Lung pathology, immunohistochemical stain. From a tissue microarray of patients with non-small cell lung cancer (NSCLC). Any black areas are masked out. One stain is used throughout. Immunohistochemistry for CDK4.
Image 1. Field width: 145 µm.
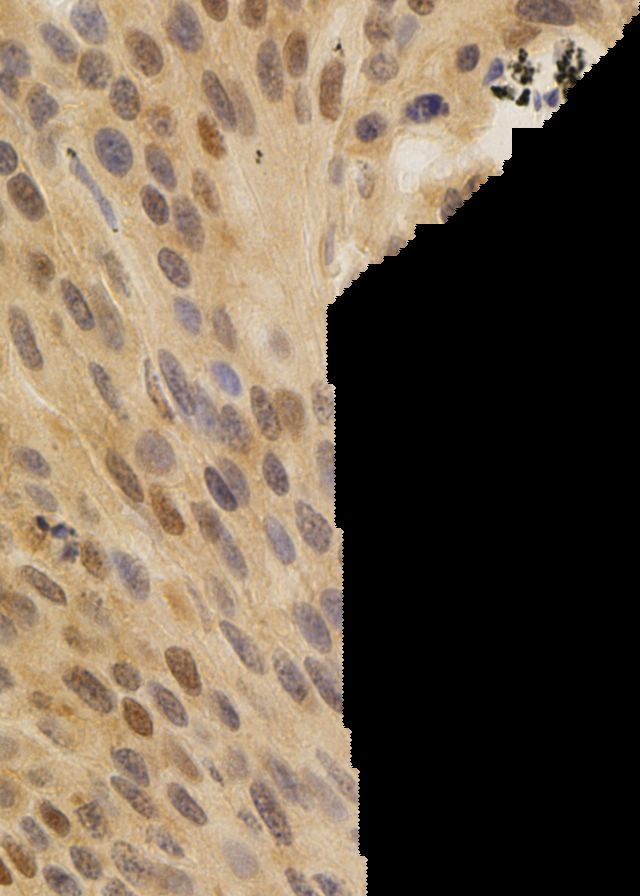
The region was marked as tumor.
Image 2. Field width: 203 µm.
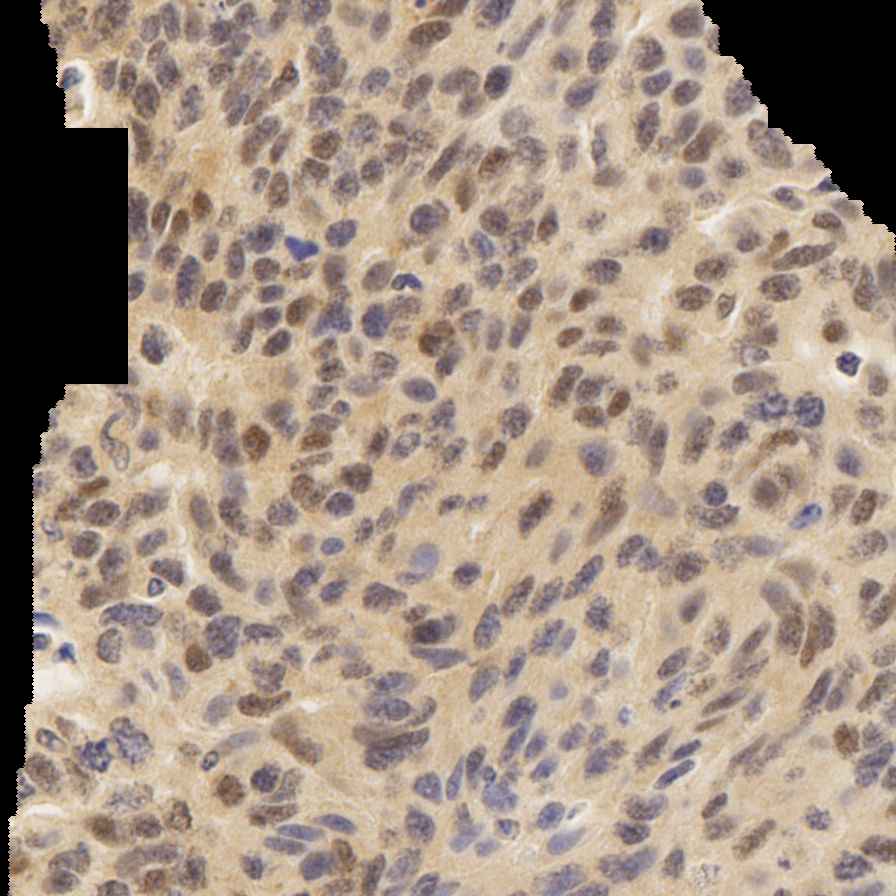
The field consists mainly of tumor.